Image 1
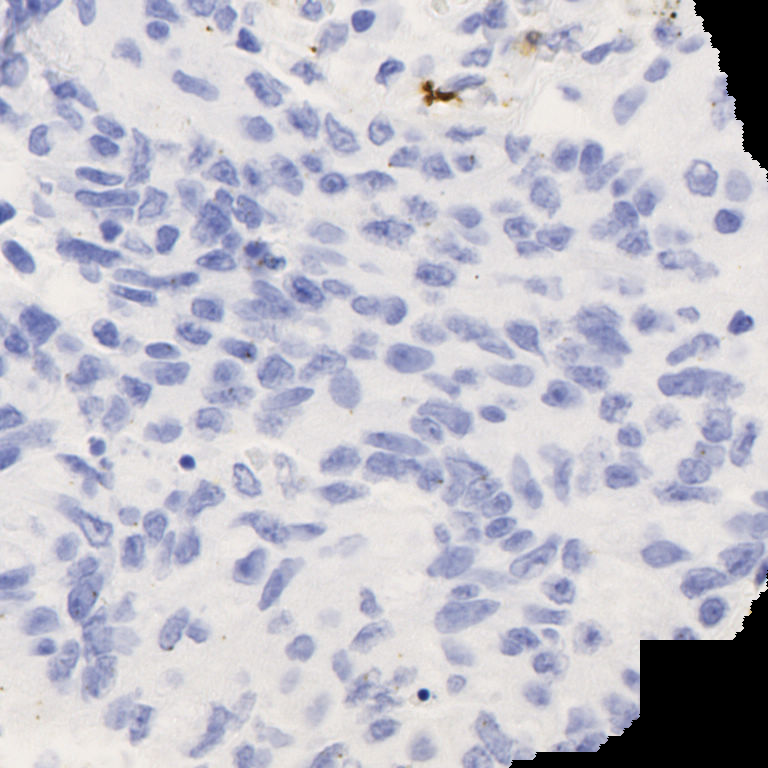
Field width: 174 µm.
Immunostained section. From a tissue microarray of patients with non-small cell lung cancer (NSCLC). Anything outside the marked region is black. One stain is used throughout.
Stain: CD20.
Tumor tissue.
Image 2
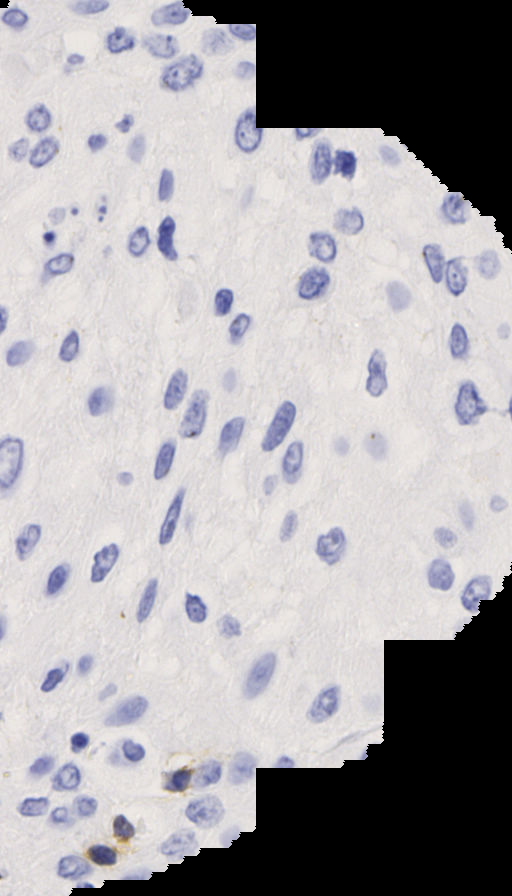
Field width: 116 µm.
This field shows tumor tissue.